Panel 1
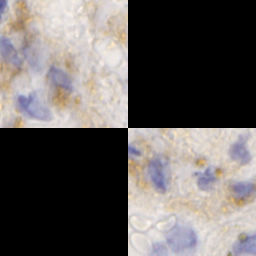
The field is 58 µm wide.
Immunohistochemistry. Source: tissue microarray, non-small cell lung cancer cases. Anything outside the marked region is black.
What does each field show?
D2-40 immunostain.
Alveoli.
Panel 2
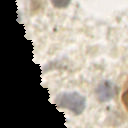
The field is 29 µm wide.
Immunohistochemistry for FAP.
Alveoli.